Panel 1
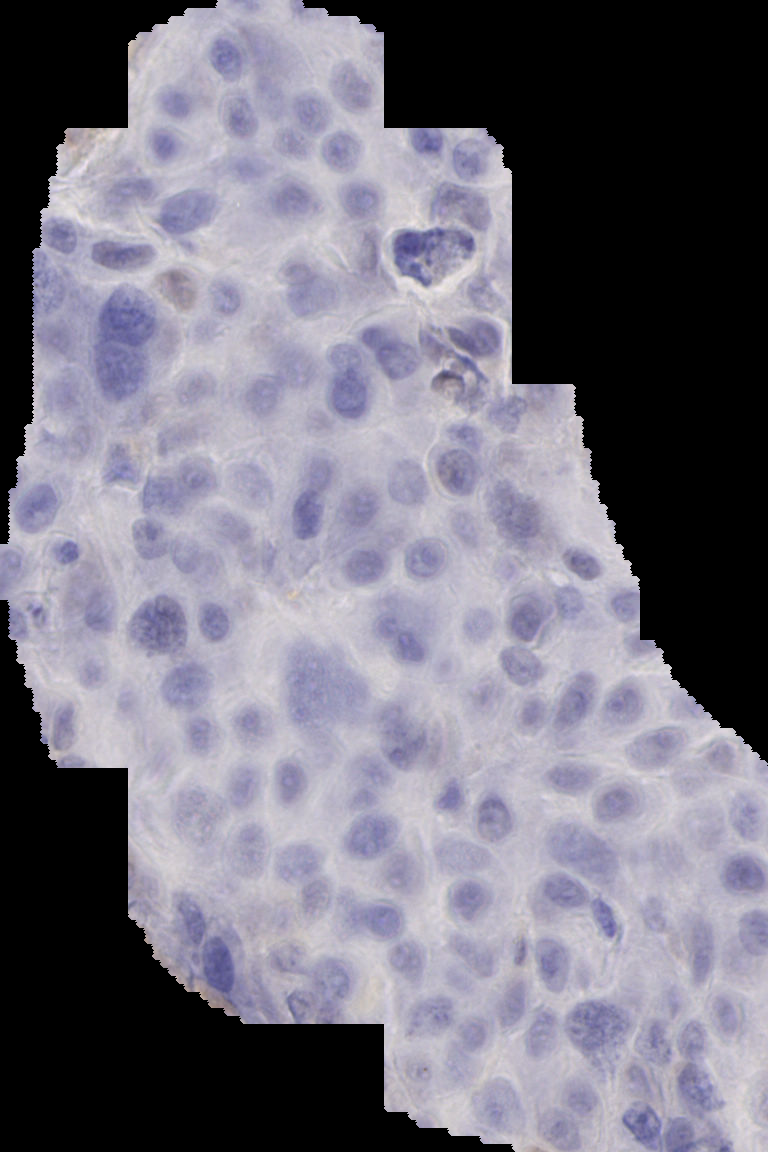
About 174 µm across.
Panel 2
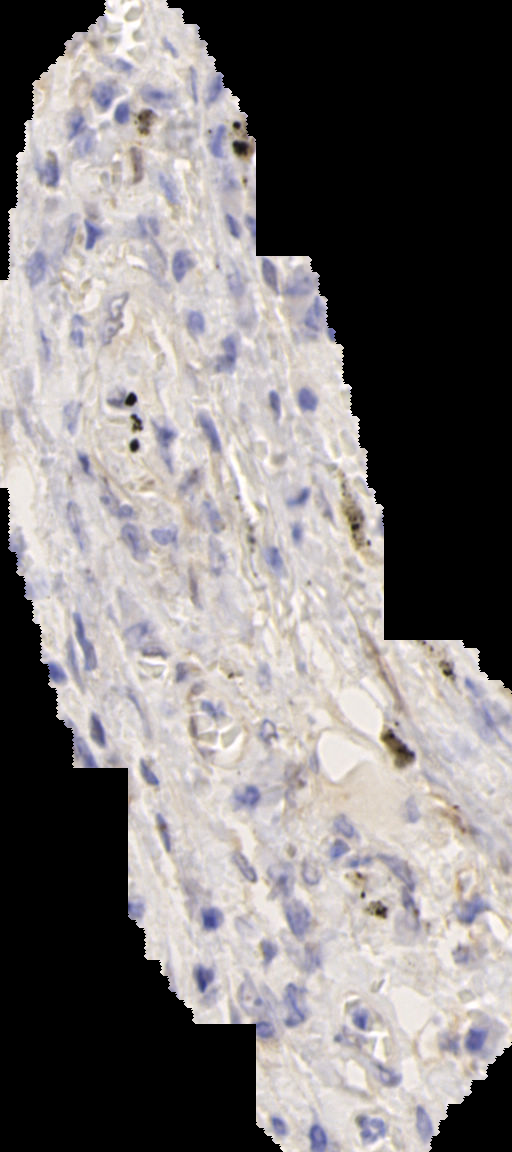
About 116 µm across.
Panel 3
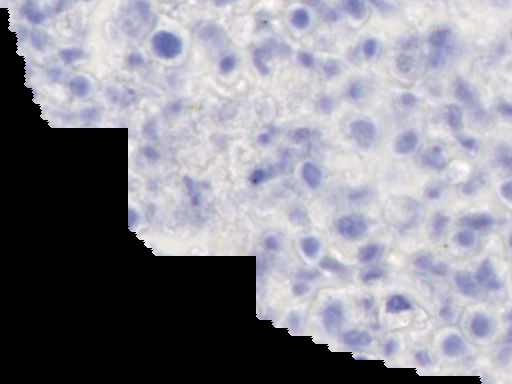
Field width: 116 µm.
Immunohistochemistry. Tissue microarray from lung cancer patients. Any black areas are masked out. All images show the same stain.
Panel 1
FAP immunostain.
The field consists mainly of tumor cells.
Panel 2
The region was marked as stromal tissue.
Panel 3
Predominantly tumor cells.